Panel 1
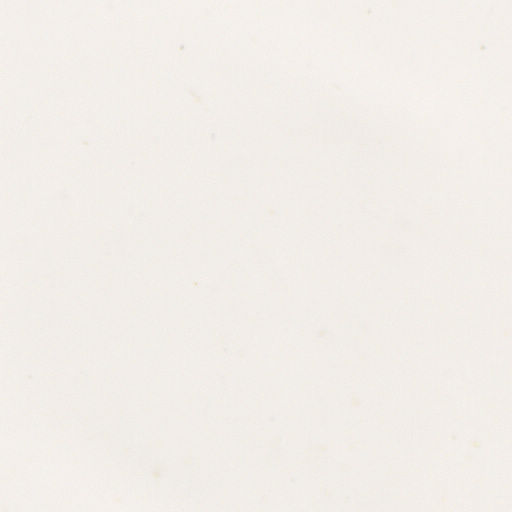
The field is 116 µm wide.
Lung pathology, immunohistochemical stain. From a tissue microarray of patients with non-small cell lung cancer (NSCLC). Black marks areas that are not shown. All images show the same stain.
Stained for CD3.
Labeled "background".
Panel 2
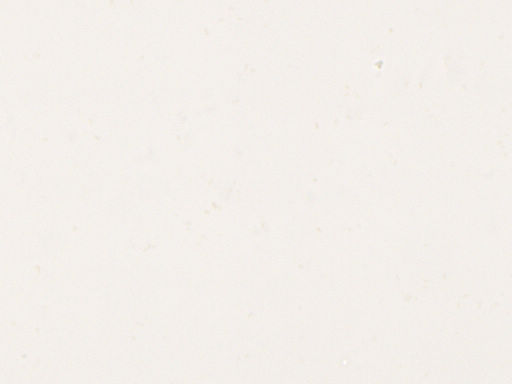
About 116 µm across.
Background.